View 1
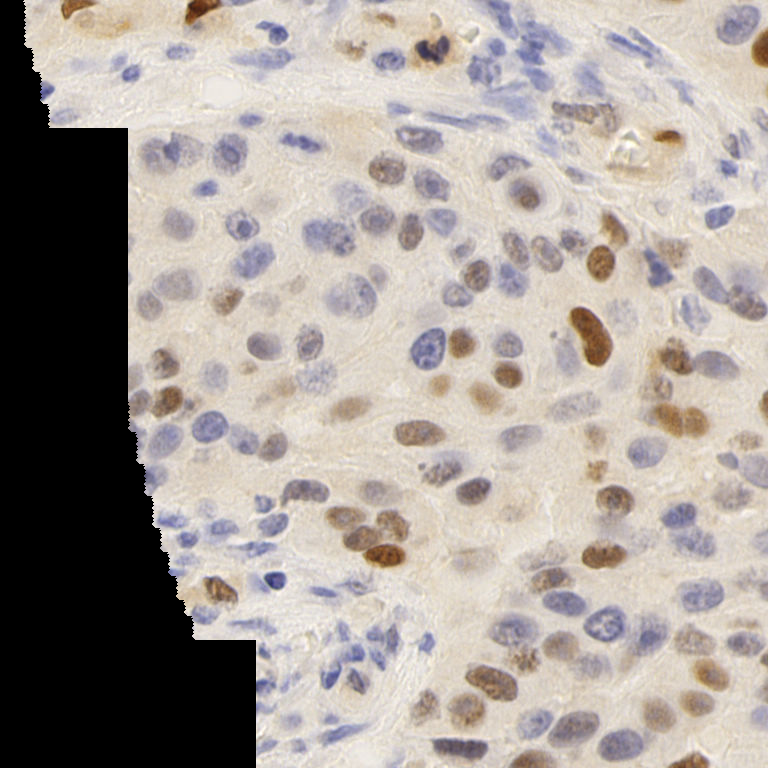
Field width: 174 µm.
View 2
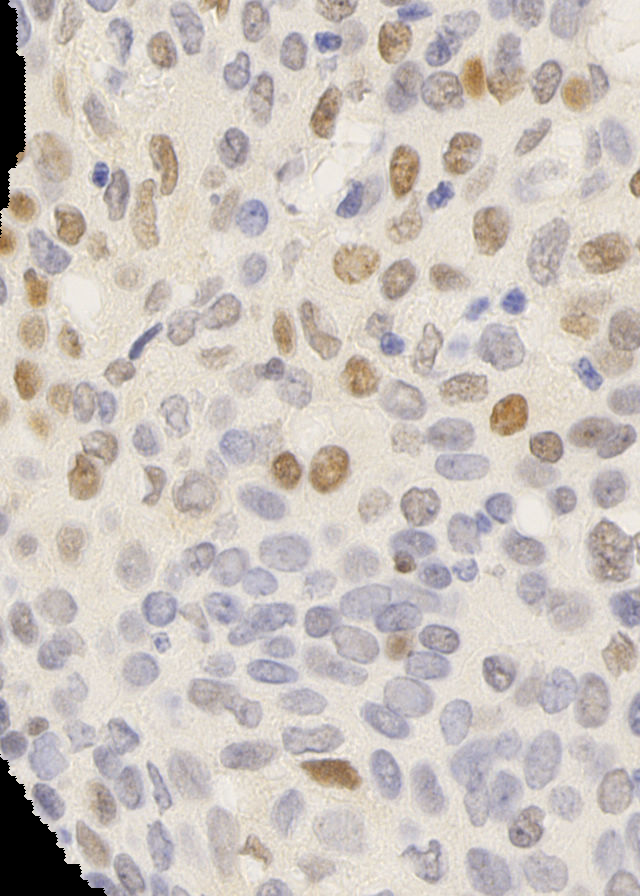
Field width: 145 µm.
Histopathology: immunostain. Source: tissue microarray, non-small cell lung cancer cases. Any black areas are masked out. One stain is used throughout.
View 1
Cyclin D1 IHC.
Tumor cells.
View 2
The region was marked as tumor cells.